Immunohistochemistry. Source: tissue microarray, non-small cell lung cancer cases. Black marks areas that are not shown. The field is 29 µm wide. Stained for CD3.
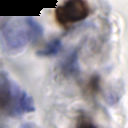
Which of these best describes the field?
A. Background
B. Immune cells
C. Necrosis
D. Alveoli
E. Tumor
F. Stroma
D. Alveoli